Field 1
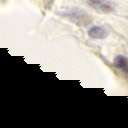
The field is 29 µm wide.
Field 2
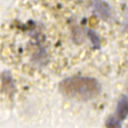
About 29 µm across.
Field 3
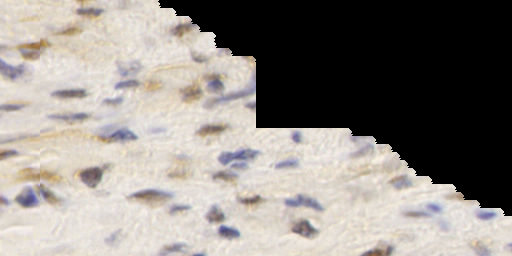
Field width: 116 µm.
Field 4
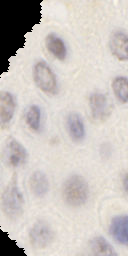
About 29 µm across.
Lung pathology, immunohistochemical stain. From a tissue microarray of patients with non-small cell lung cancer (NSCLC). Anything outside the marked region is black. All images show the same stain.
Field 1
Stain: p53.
This field shows alveoli.
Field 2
The region was marked as alveoli.
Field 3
The region was marked as stroma.
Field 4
Predominantly tumor tissue.